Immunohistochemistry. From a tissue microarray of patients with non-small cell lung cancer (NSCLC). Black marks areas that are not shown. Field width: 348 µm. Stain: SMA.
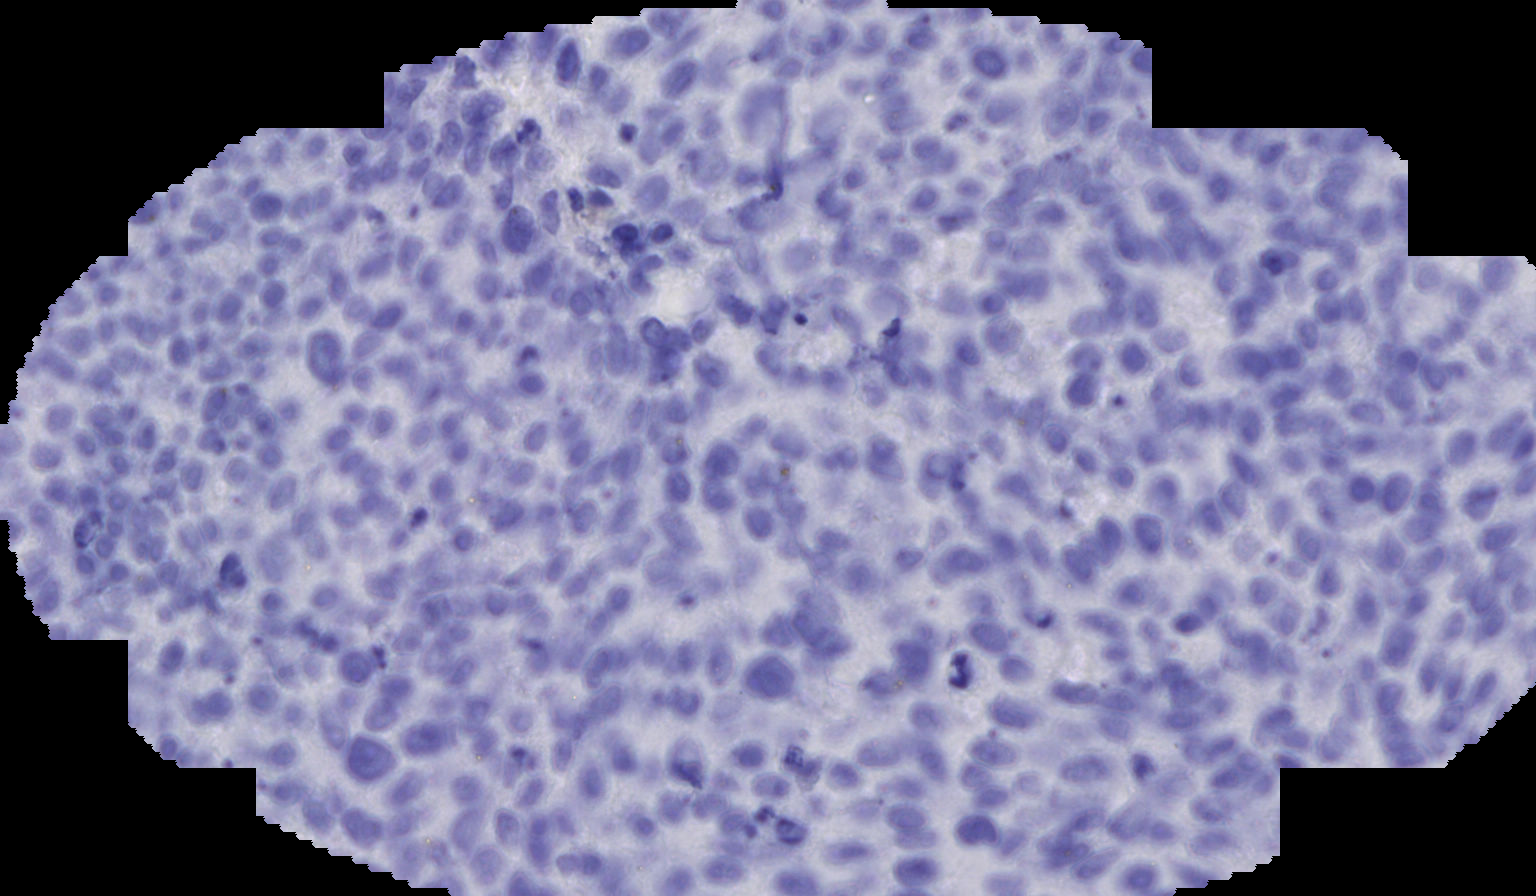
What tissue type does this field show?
Tumor cells.